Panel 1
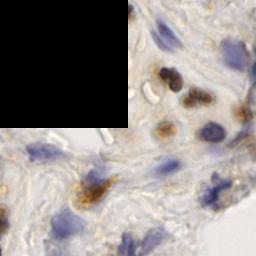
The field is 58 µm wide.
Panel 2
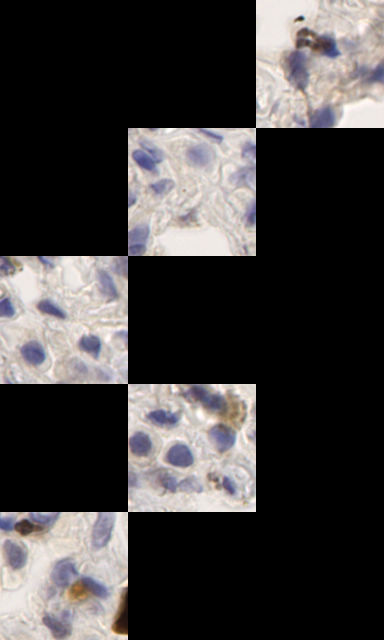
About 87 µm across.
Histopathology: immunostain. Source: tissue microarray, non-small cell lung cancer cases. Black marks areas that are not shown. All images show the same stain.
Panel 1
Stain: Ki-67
Tissue: alveoli
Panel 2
Tissue: alveoli